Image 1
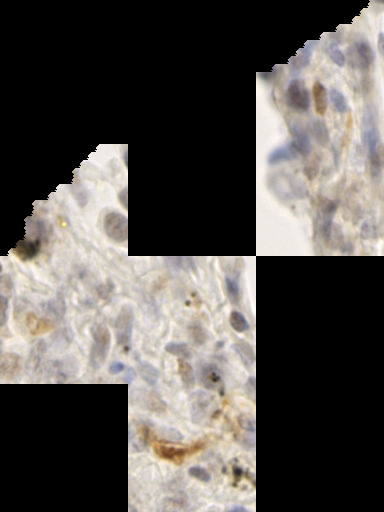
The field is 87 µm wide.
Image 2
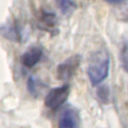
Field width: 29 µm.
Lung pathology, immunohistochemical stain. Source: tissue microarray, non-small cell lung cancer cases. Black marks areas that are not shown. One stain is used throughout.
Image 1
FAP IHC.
Predominantly alveolar tissue.
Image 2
This field shows alveolar tissue.